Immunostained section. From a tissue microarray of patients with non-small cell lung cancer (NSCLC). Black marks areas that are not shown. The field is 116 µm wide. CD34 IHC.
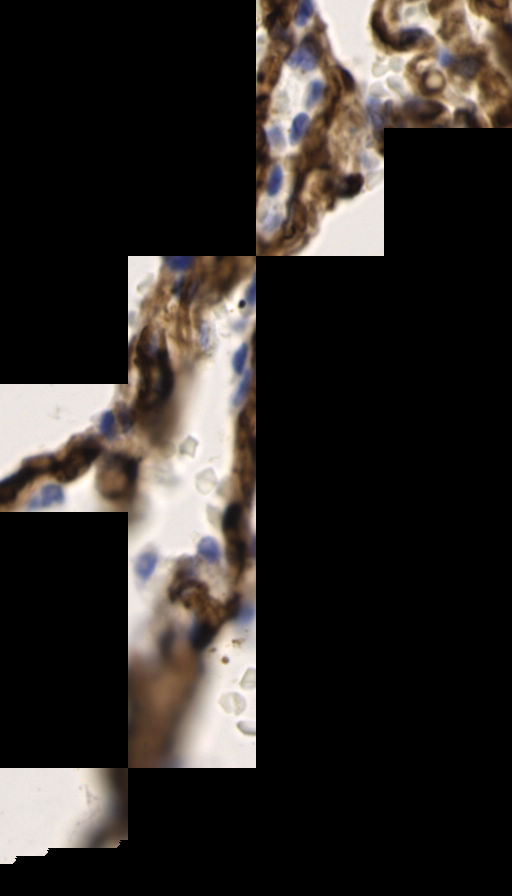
{"tissue": "alveoli"}